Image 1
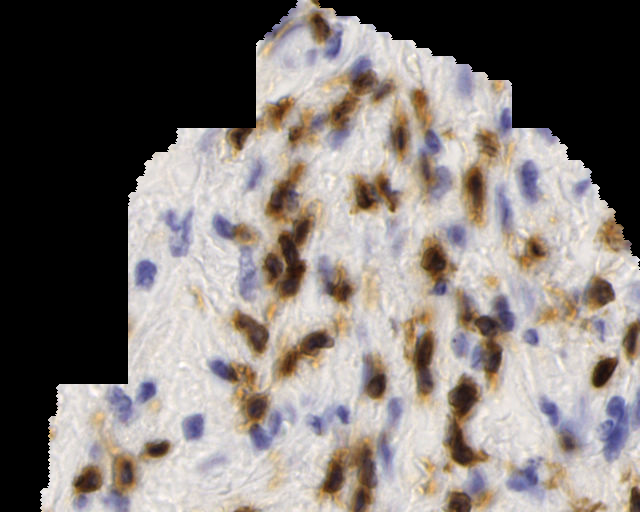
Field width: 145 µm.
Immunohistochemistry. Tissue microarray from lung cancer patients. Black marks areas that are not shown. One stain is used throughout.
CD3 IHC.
Tissue type: immune cells.
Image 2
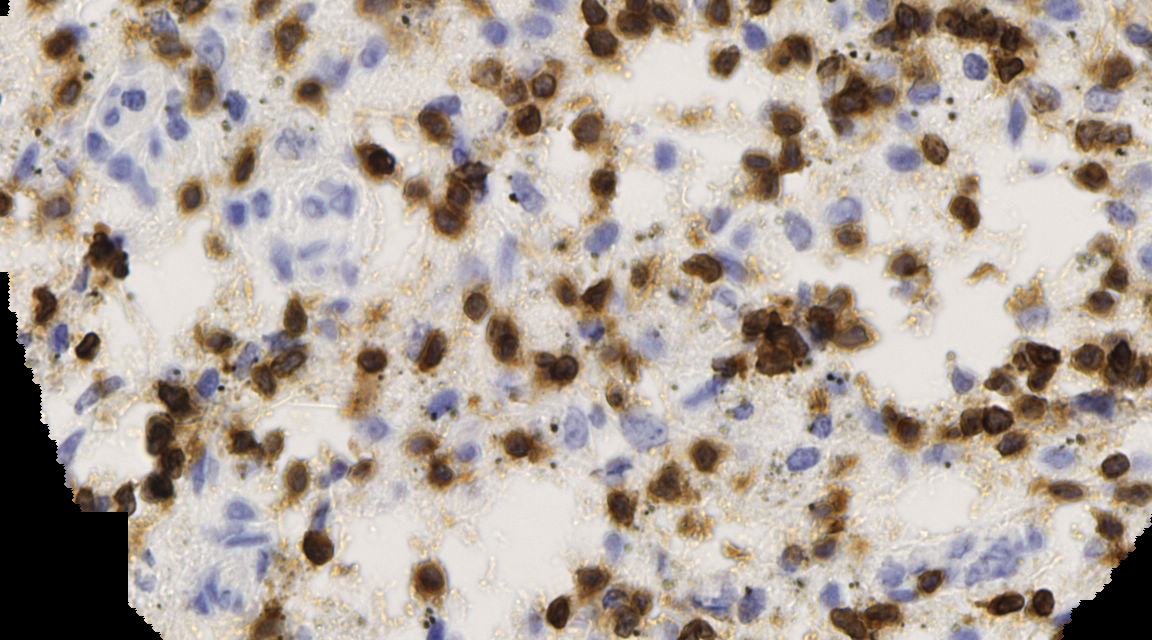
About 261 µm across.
Predominantly immune cells.
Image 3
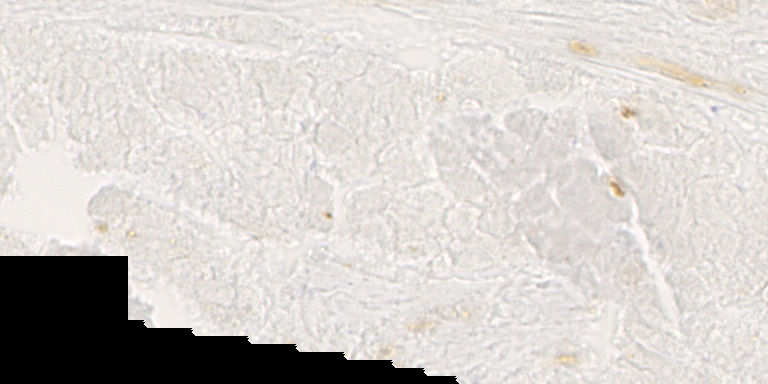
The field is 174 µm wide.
The region was marked as necrosis.
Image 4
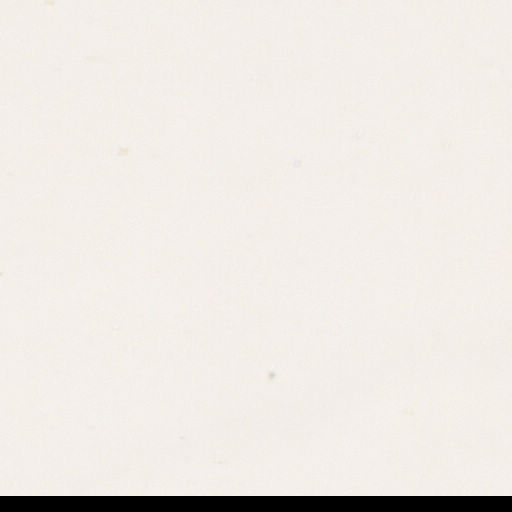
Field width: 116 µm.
Background.